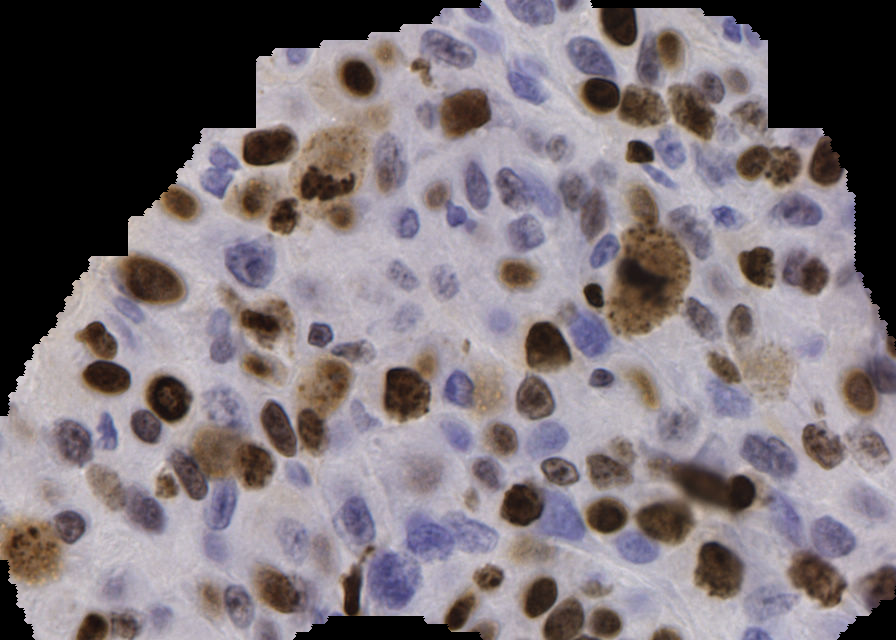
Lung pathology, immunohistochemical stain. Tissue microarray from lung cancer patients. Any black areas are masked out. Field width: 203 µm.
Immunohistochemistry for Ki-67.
{"tissue": "tumor"}